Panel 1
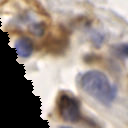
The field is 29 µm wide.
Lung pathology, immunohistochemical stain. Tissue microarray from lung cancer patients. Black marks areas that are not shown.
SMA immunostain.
This field shows alveolar tissue.
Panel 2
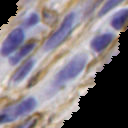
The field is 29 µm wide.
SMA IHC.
Tissue type: stroma.
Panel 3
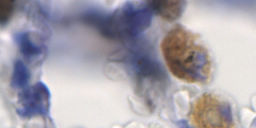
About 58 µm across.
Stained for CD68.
This field shows alveolar tissue.
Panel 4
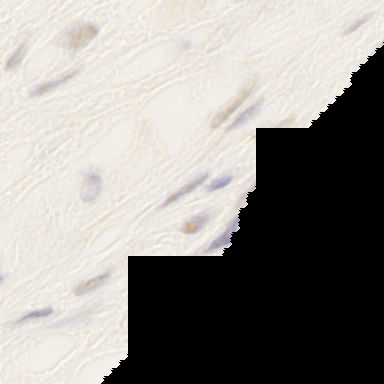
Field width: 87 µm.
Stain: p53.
The region was marked as stroma.